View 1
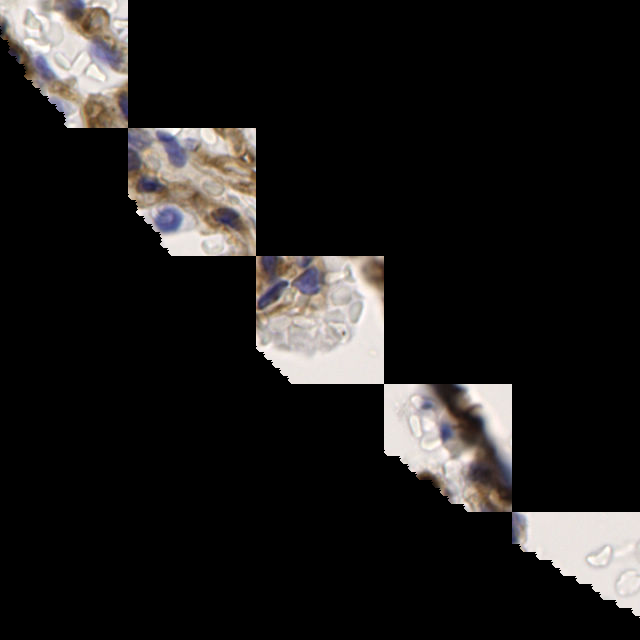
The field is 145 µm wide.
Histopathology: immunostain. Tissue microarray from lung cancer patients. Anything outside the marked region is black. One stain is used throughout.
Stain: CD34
Tissue: alveoli
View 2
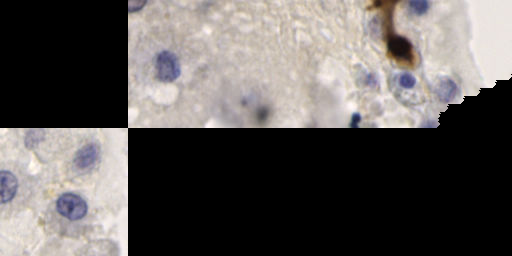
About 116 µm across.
Tissue: alveoli
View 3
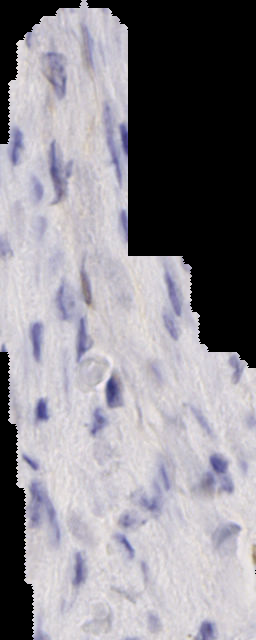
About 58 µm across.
Tissue: stroma